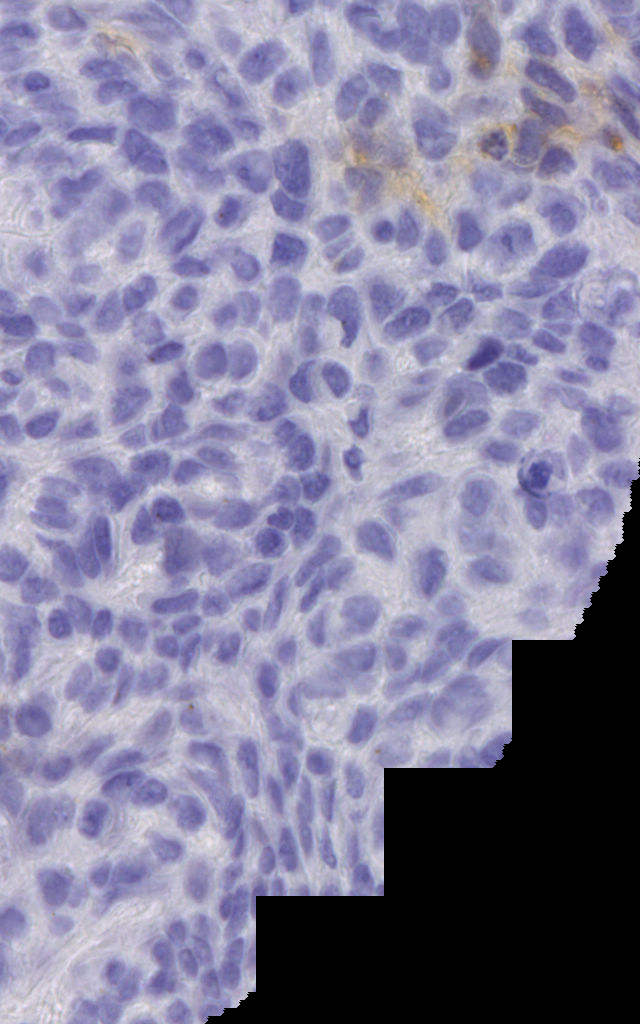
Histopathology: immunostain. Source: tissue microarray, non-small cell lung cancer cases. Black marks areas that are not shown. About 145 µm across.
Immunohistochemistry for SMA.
Tissue type: tumor tissue.